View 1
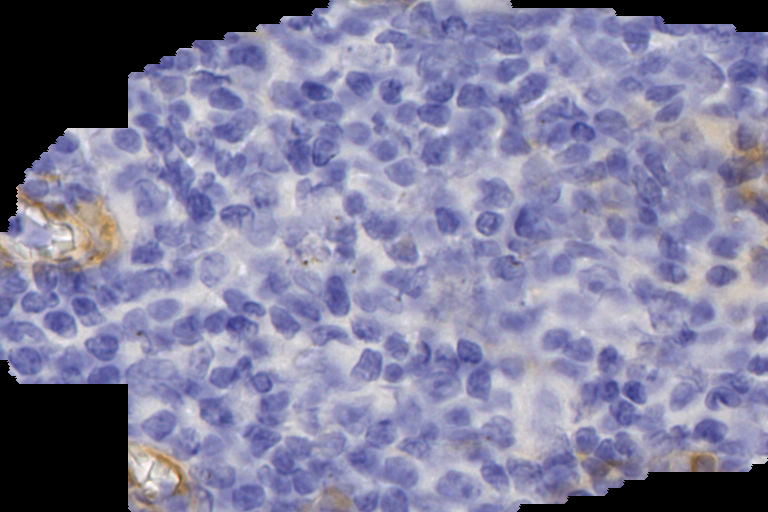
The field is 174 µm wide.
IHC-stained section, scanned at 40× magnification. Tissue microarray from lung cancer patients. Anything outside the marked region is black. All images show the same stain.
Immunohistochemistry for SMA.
This field shows immune cells.
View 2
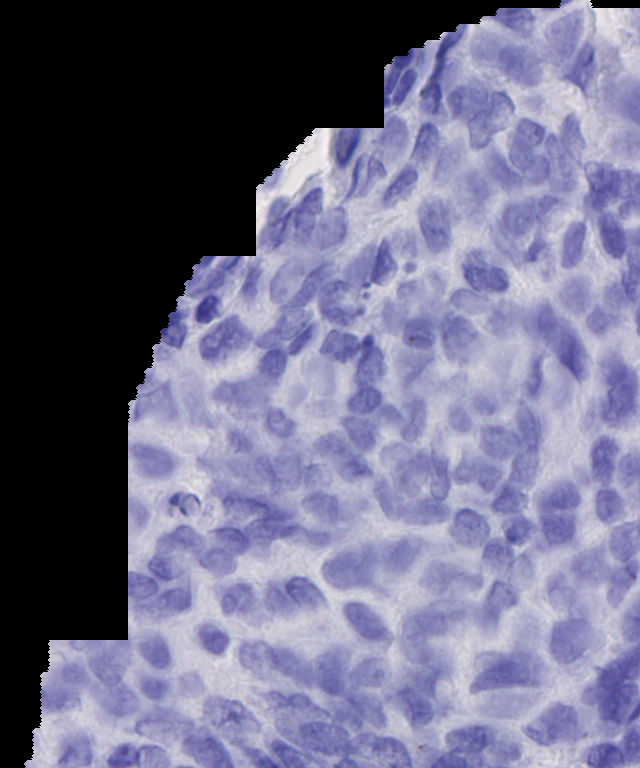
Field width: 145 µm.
This field shows tumor.